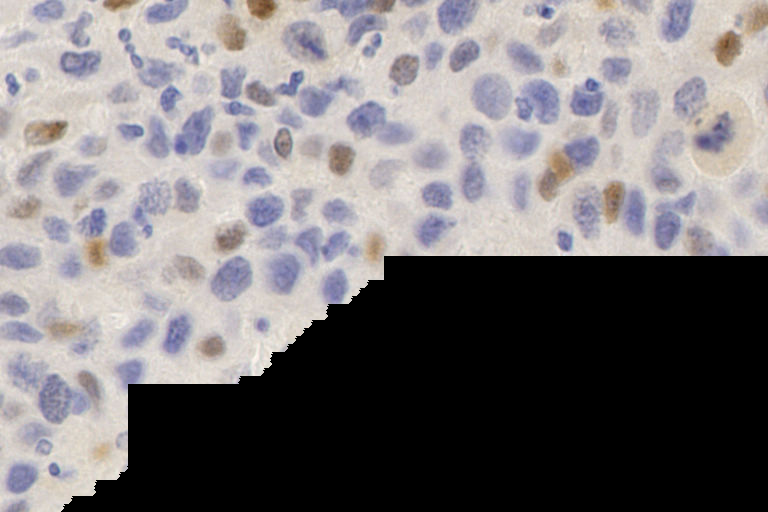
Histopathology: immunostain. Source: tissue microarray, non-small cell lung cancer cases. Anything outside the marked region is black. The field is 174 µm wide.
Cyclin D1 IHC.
{"tissue": "tumor"}